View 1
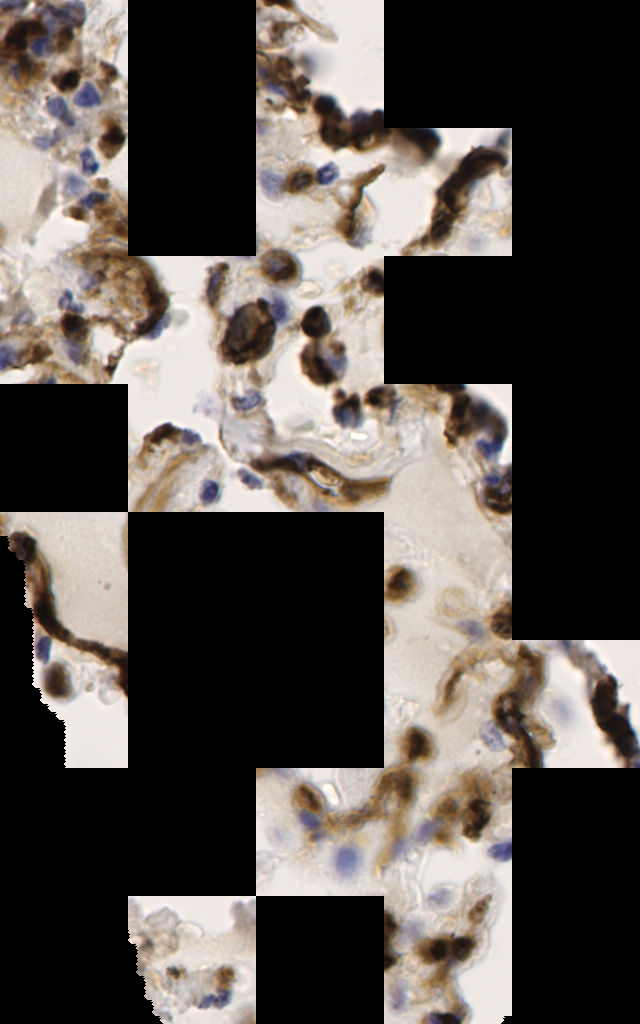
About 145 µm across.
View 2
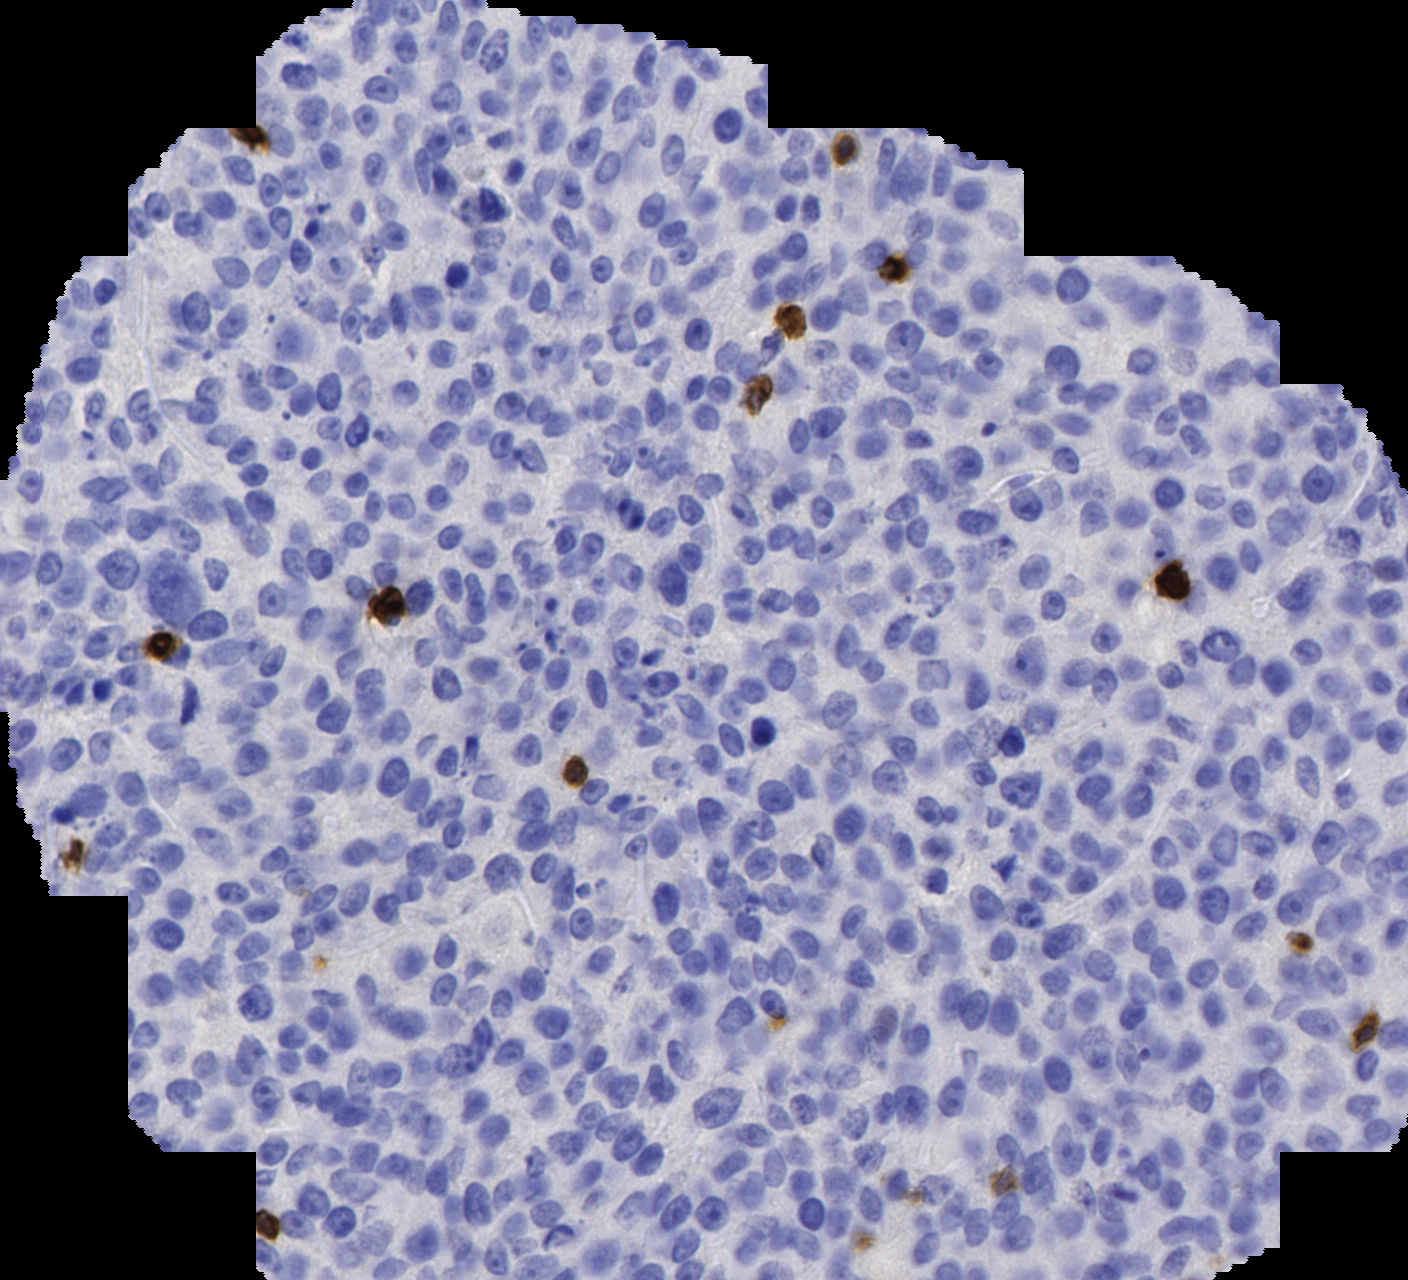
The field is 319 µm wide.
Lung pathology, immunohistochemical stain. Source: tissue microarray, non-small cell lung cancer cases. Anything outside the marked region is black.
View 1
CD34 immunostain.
The field consists mainly of alveolar tissue.
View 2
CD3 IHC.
The region was marked as tumor.